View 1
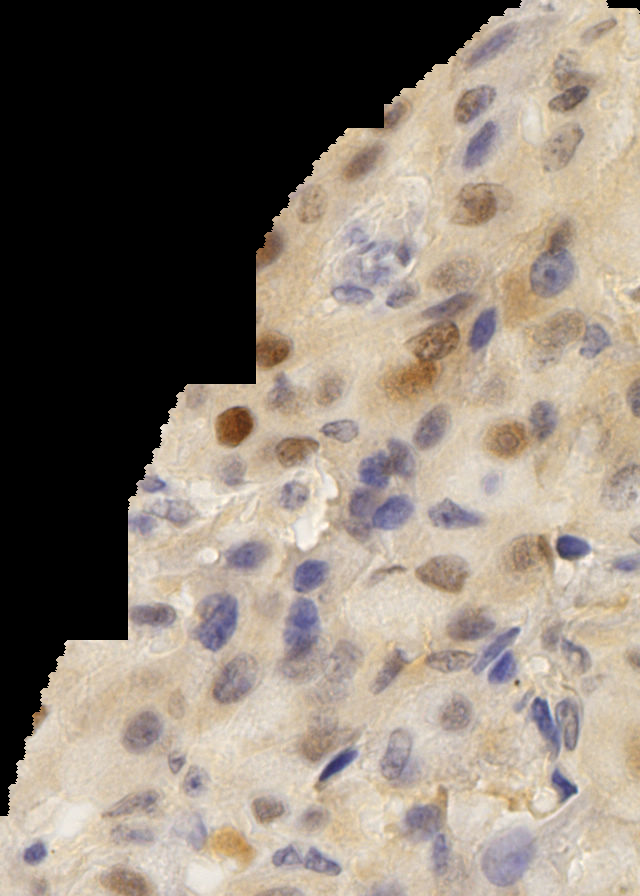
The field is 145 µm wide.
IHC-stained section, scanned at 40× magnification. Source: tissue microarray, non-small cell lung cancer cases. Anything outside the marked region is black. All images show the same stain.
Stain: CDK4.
{"tissue": "tumor"}
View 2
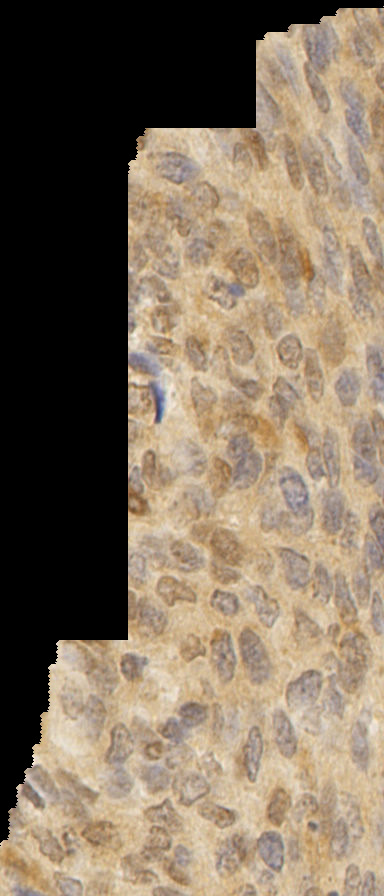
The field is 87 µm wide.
{"tissue": "tumor"}